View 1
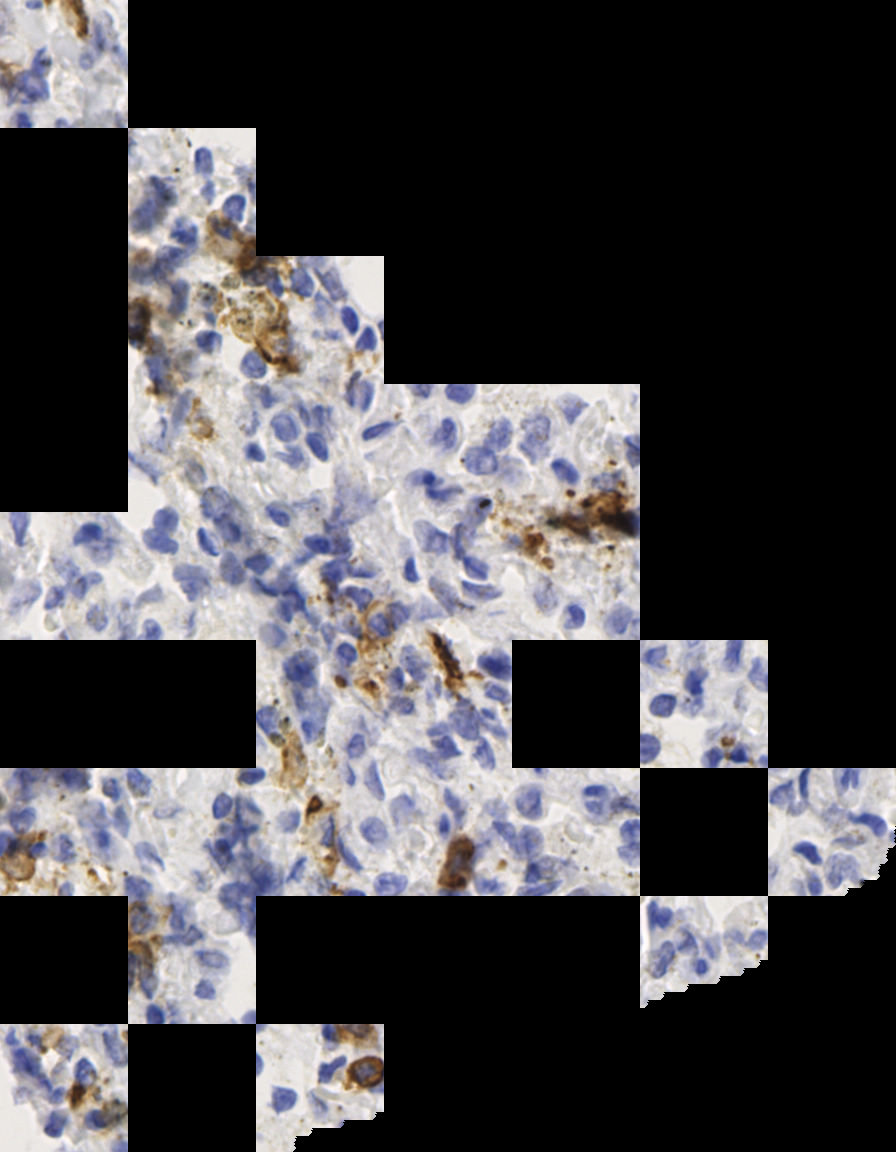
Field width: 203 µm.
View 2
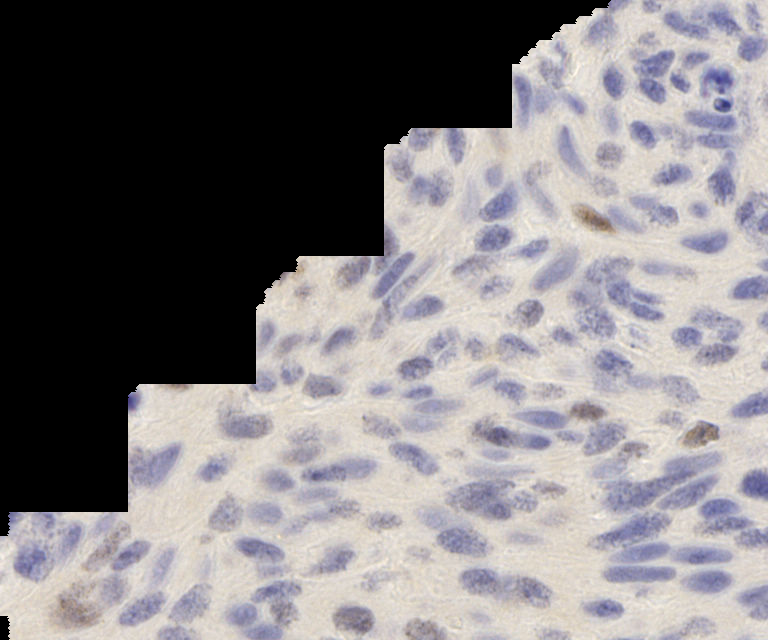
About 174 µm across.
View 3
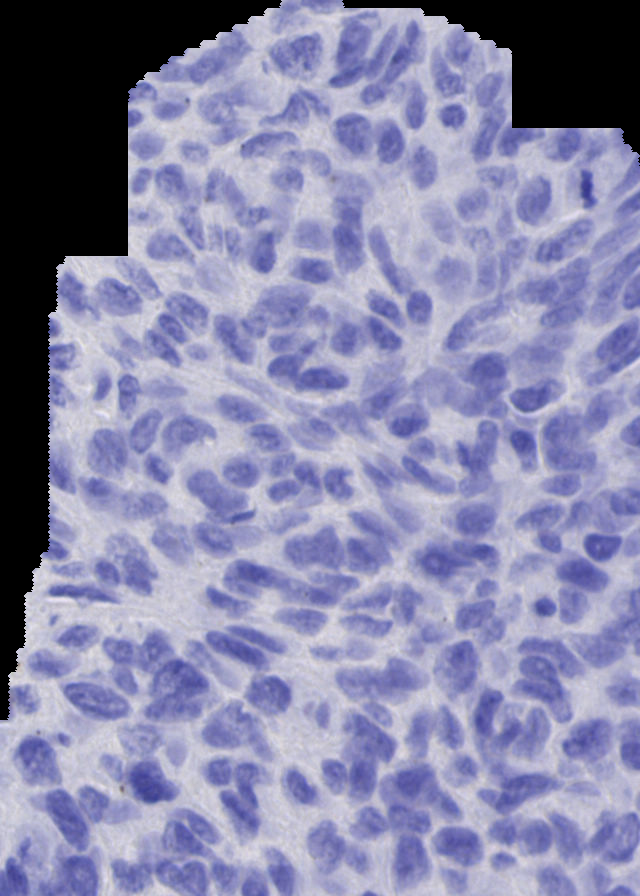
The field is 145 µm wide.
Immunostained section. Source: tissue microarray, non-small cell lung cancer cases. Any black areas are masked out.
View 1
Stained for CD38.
The field consists mainly of alveoli.
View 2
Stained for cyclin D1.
The region was marked as tumor.
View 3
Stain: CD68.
This field shows tumor.